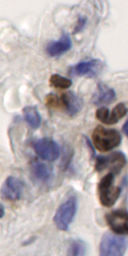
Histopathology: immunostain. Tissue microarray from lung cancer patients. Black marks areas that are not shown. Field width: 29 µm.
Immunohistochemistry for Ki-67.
Predominantly alveoli.